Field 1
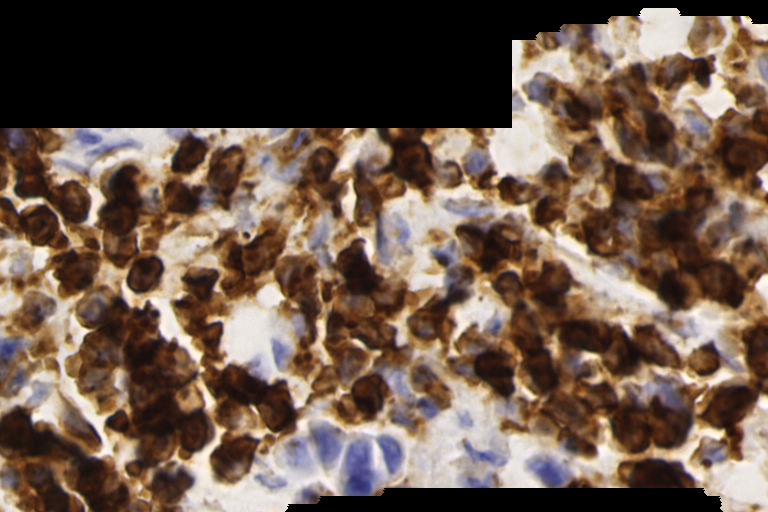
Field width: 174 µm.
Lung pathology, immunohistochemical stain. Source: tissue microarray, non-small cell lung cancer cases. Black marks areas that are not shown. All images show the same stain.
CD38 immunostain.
Immune cells.
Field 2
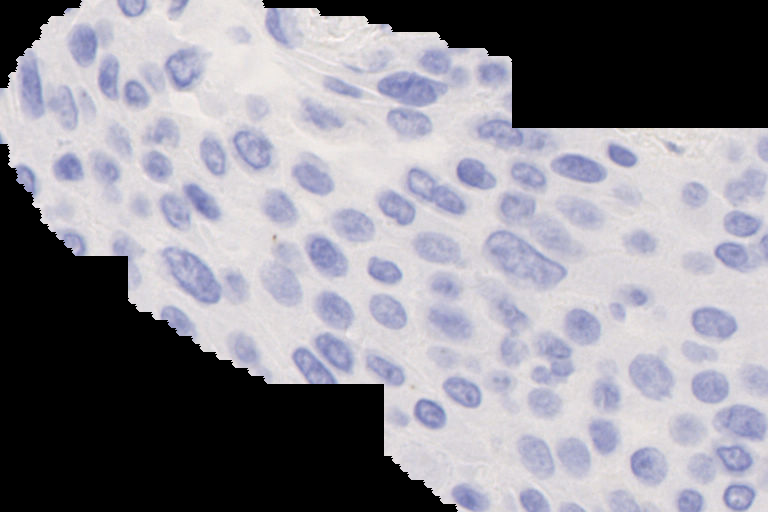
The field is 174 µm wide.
This field shows tumor cells.
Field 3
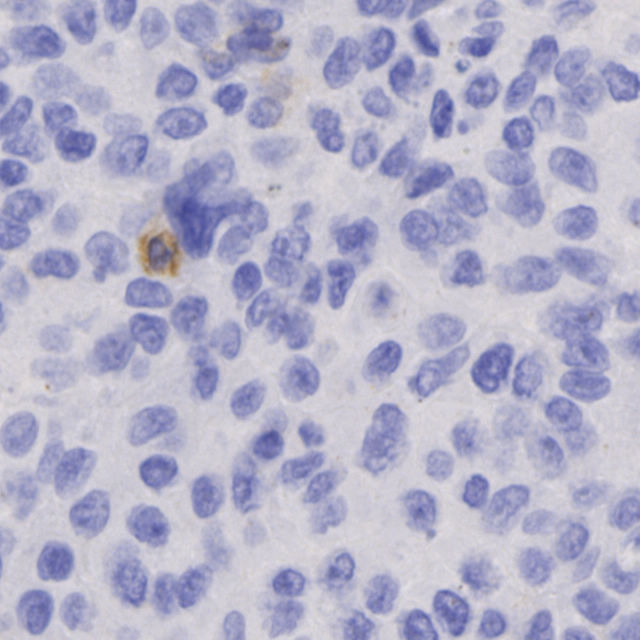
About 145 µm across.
Predominantly tumor cells.